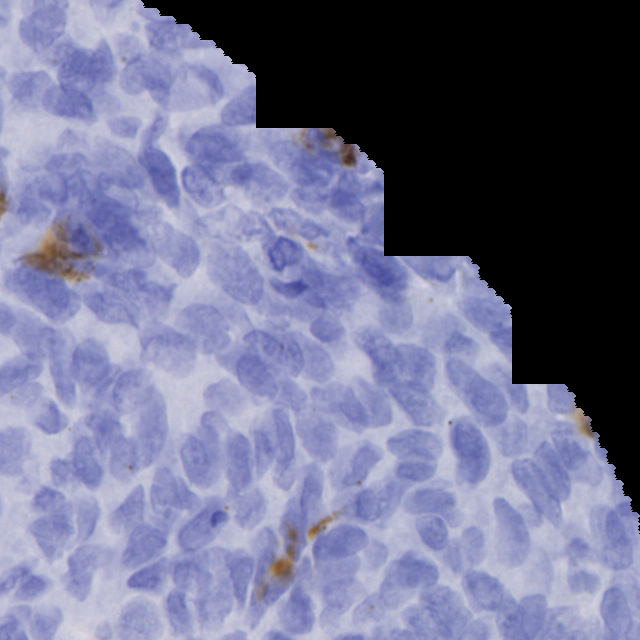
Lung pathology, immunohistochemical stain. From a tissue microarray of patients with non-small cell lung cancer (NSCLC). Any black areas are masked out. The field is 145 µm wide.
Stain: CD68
Tissue: tumor